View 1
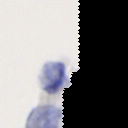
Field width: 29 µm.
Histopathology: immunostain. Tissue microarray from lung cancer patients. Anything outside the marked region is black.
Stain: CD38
Tissue: alveoli
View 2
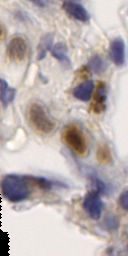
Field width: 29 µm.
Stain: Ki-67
Tissue: alveoli
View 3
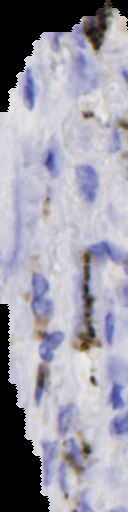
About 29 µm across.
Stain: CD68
Tissue: stroma